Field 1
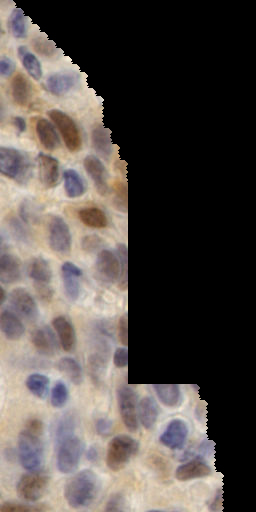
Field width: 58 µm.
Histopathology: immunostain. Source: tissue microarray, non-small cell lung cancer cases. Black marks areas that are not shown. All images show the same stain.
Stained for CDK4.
Predominantly tumor tissue.
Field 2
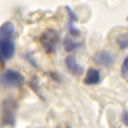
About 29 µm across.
Alveoli.